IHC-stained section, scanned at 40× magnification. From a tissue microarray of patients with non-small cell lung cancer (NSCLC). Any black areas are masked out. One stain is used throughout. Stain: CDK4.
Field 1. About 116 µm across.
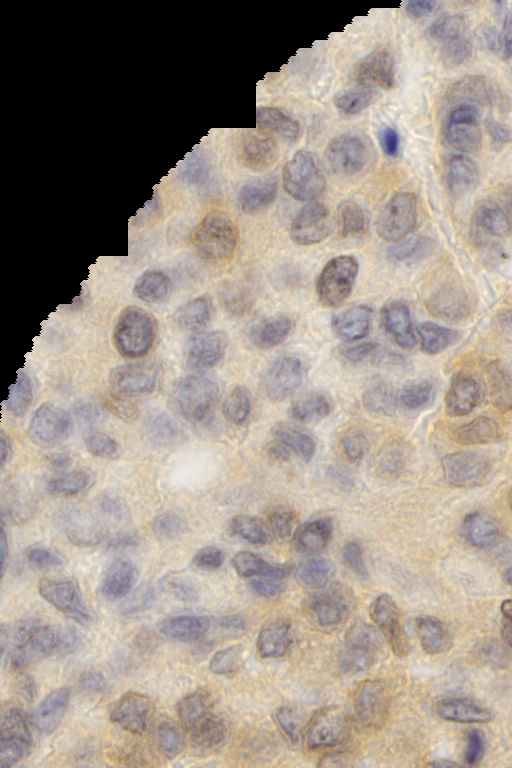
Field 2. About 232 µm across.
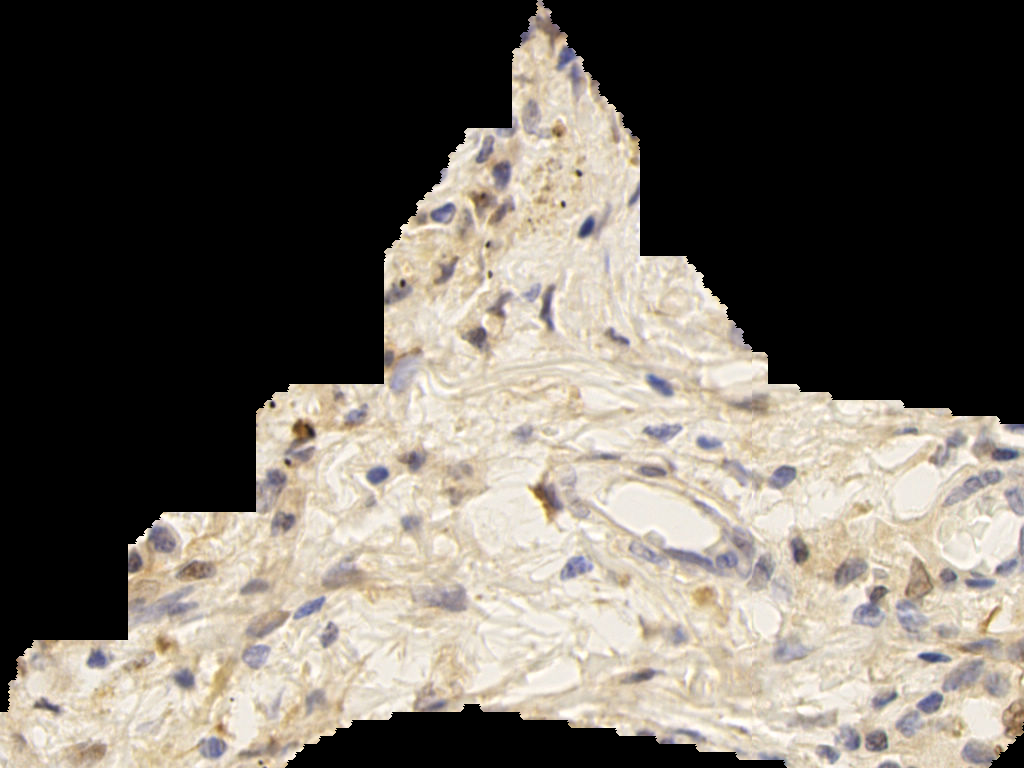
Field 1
Tissue: tumor
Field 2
Tissue: stroma